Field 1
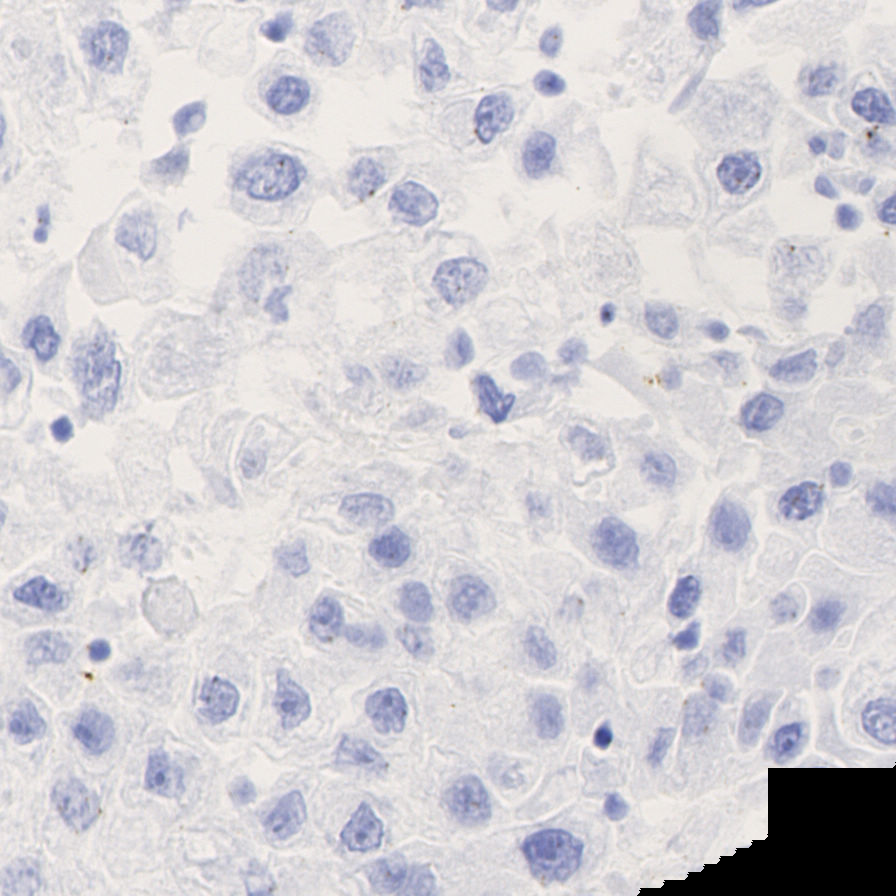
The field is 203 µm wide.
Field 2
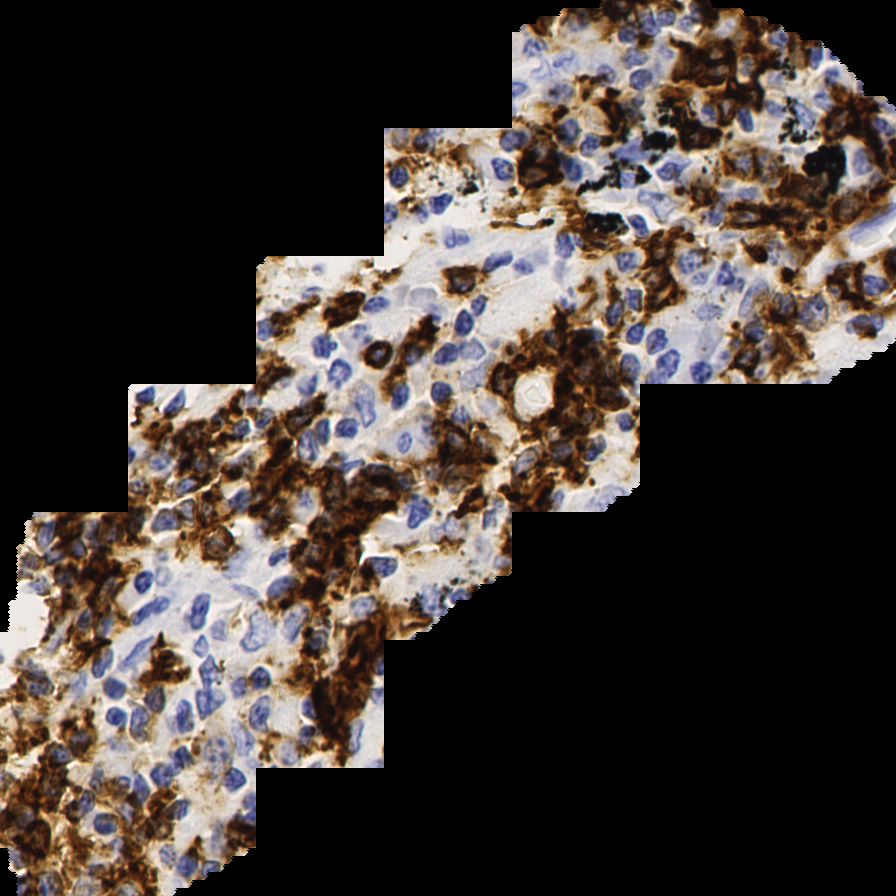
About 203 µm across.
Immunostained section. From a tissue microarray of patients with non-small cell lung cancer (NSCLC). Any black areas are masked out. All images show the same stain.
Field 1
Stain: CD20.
Tumor cells.
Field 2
Immune cells.